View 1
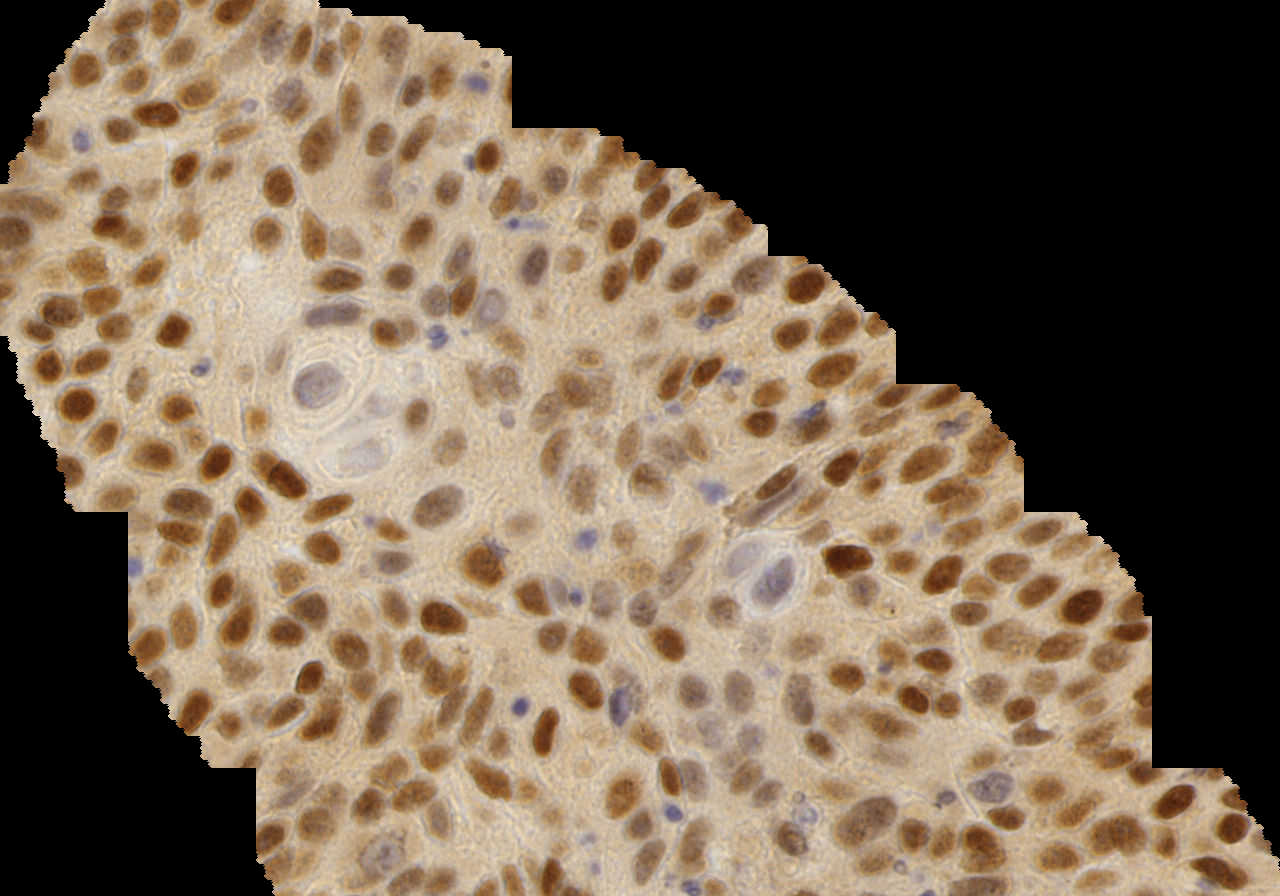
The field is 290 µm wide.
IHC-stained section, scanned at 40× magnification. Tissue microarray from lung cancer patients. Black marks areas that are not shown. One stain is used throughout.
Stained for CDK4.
The field consists mainly of tumor cells.
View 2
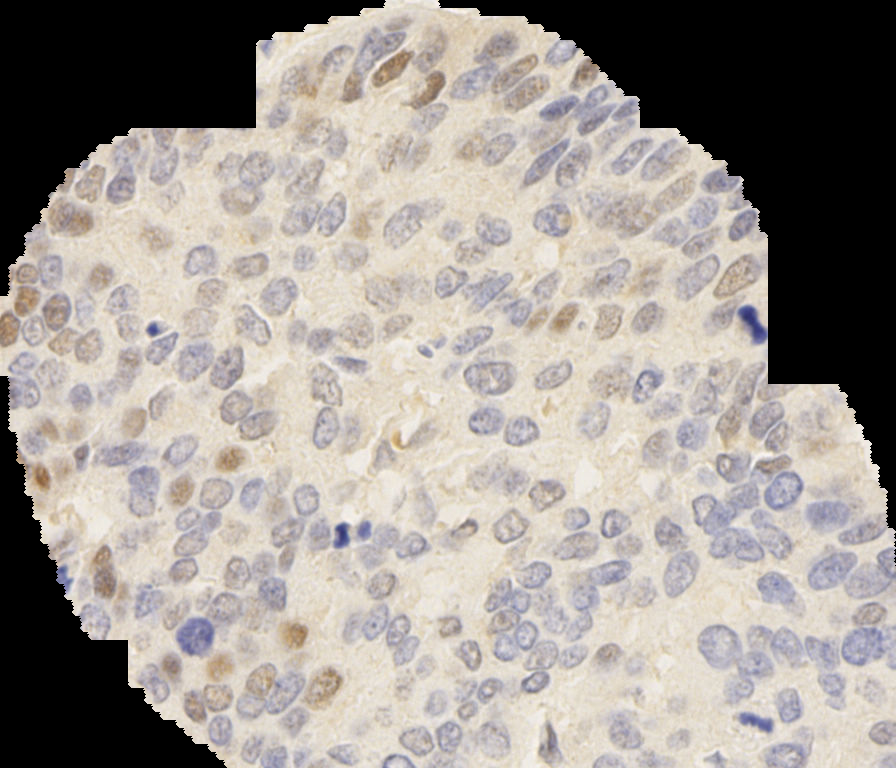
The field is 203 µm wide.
This field shows tumor cells.
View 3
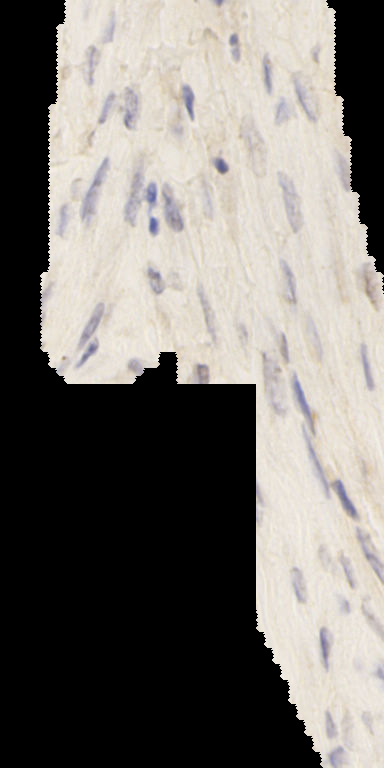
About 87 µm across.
Stromal tissue.
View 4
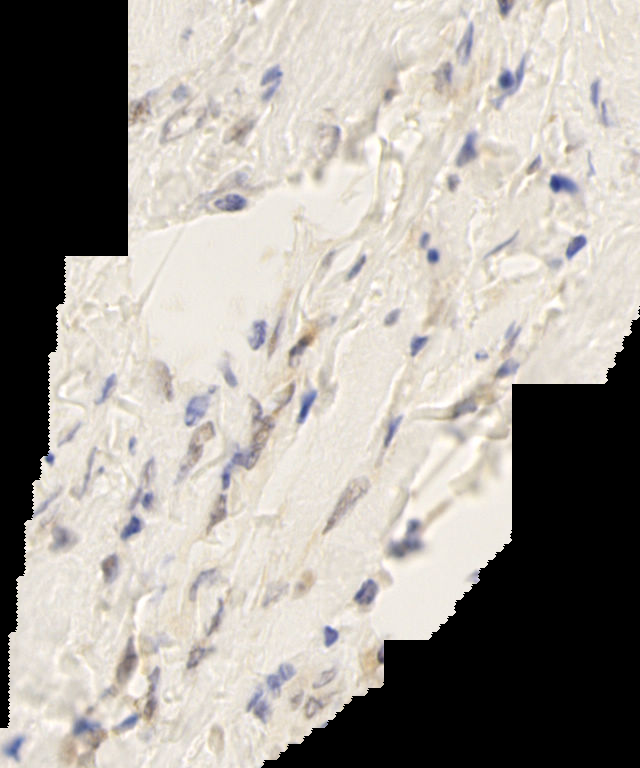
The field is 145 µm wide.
The field consists mainly of stromal tissue.